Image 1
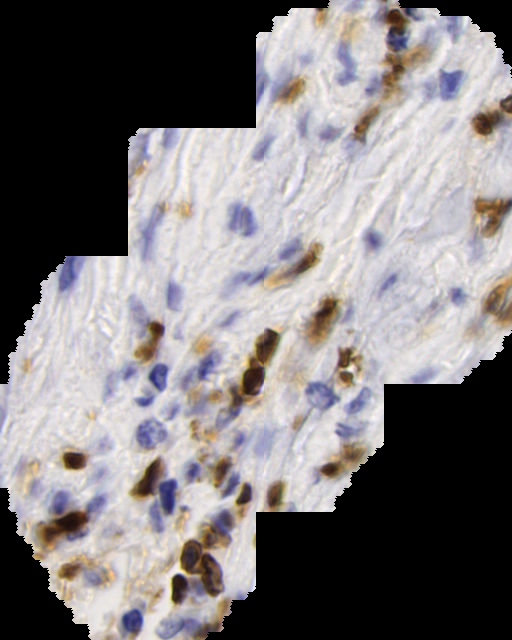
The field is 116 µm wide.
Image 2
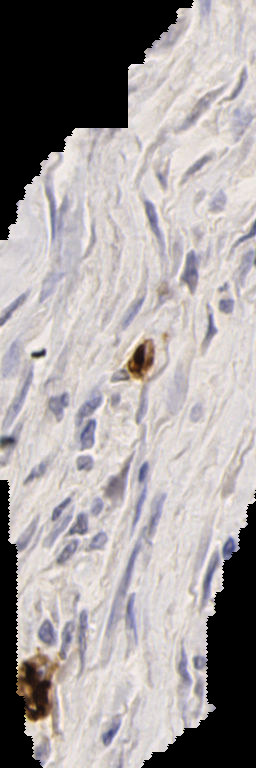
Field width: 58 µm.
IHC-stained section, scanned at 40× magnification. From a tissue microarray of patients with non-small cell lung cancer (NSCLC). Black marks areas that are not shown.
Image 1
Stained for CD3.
Tissue type: stroma.
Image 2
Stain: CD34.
Tissue type: stroma.